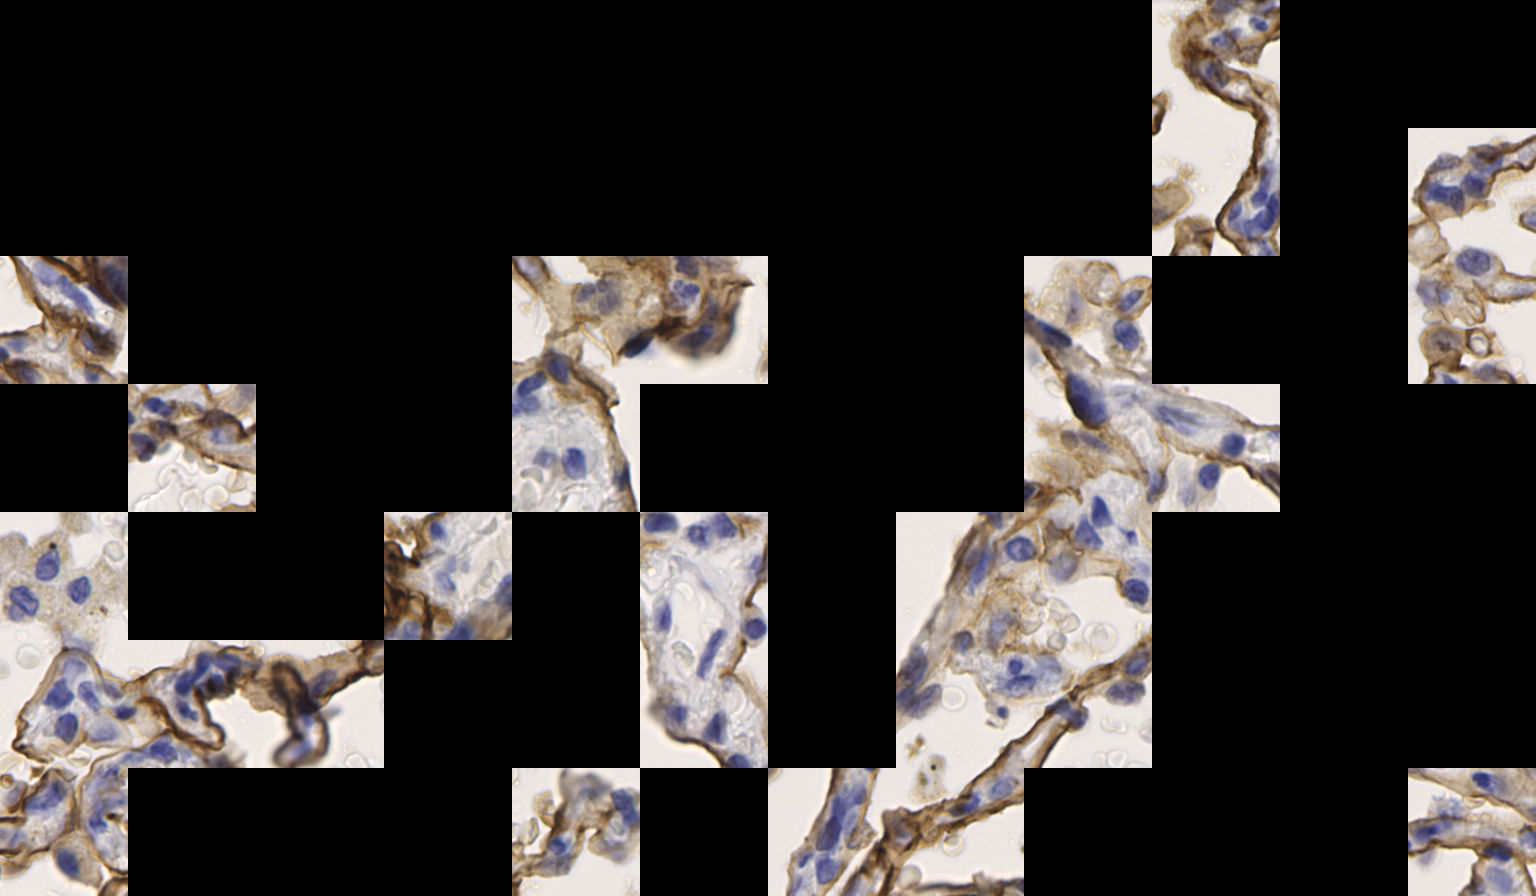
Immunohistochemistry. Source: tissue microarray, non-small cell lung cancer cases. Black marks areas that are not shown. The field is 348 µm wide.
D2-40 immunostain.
Alveolar tissue.